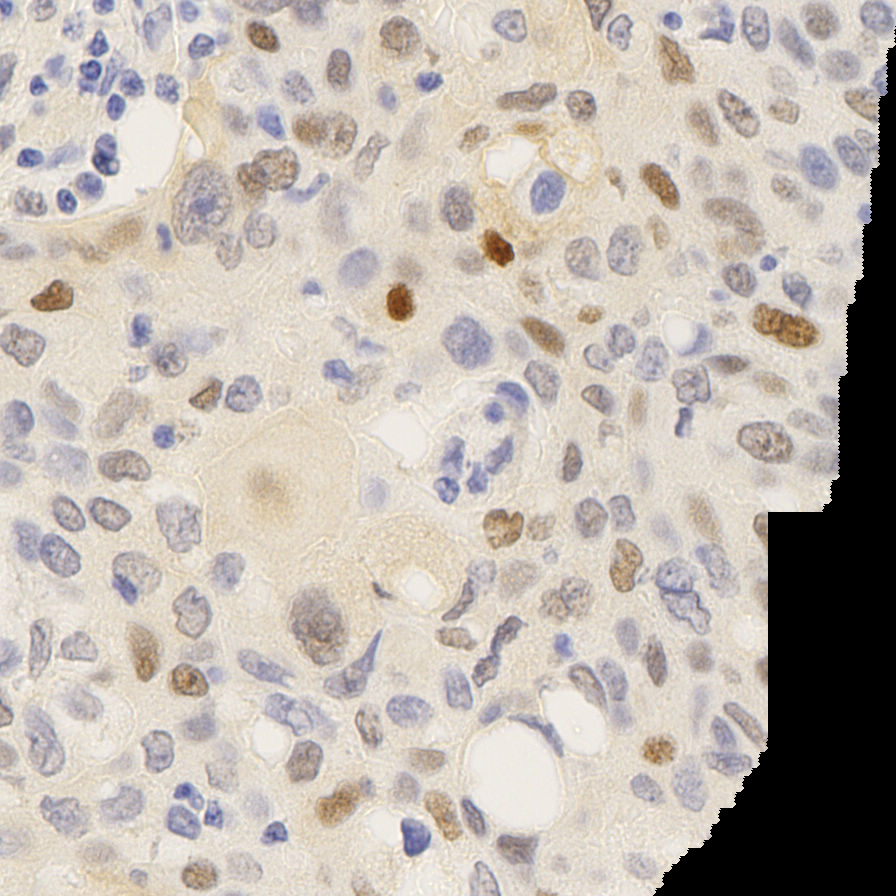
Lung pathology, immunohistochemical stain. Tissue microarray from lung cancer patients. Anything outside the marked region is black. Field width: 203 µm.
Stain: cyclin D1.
Predominantly tumor tissue.